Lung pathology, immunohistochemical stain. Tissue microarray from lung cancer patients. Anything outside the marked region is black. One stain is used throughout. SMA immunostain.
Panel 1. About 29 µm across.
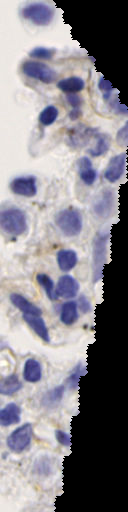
{"tissue": "alveoli"}
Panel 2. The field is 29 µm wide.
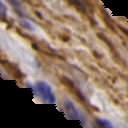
{"tissue": "stroma"}
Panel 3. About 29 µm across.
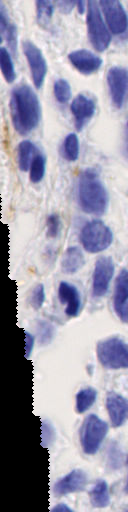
{"tissue": "tumor"}
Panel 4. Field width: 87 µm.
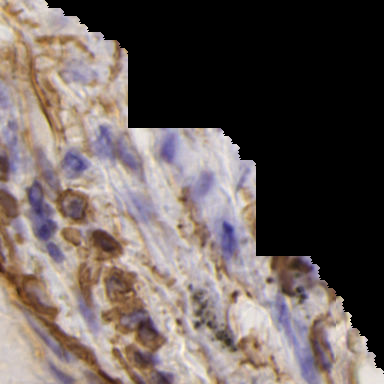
{"tissue": "stroma"}